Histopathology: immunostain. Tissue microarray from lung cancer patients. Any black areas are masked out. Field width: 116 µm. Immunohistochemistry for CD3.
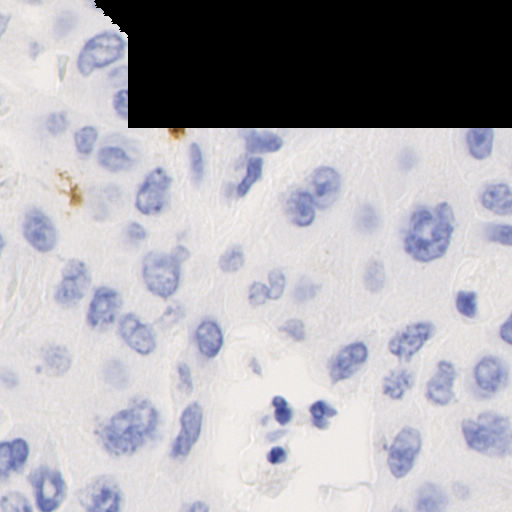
Tissue: tumor